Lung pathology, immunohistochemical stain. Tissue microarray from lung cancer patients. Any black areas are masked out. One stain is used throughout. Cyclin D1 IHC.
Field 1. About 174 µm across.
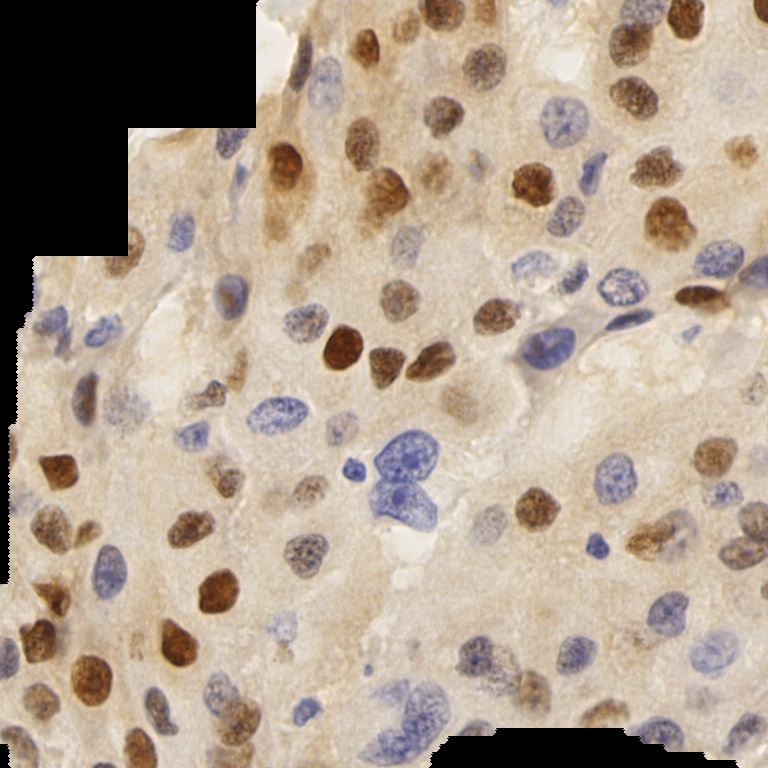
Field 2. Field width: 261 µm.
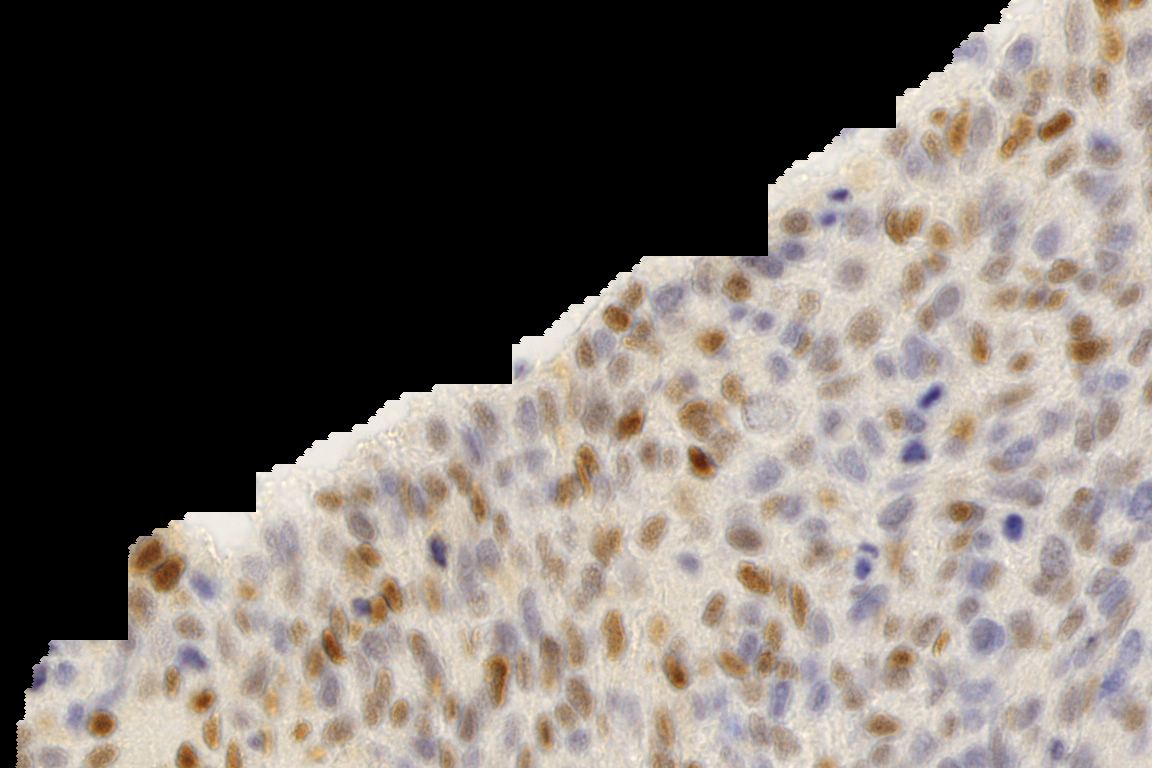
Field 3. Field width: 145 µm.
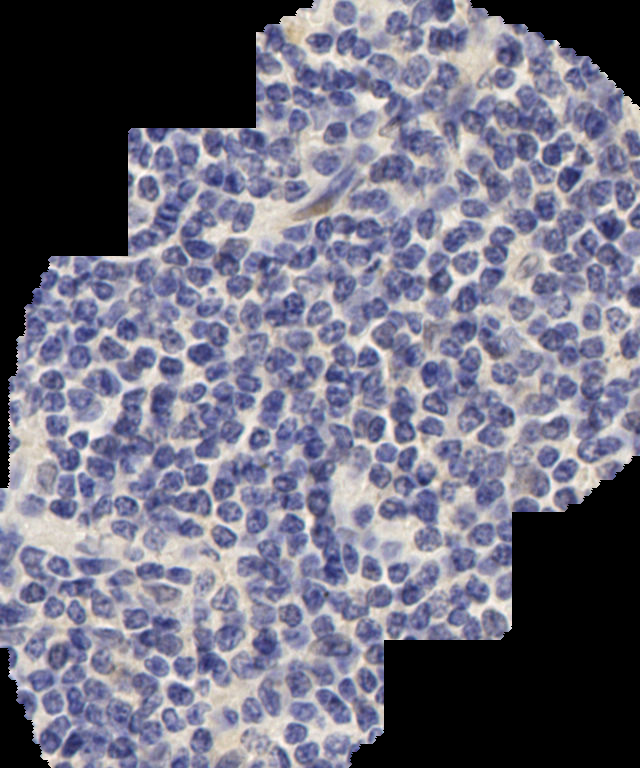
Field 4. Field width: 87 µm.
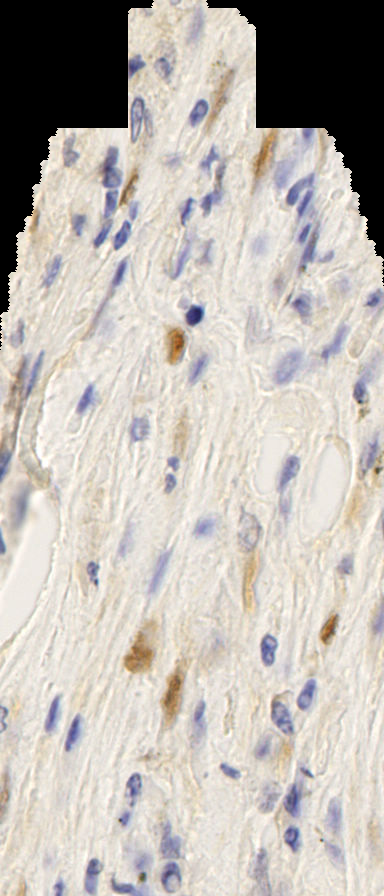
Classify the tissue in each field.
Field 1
Tumor cells.
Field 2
Tumor cells.
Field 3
Immune cells.
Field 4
Stromal tissue.